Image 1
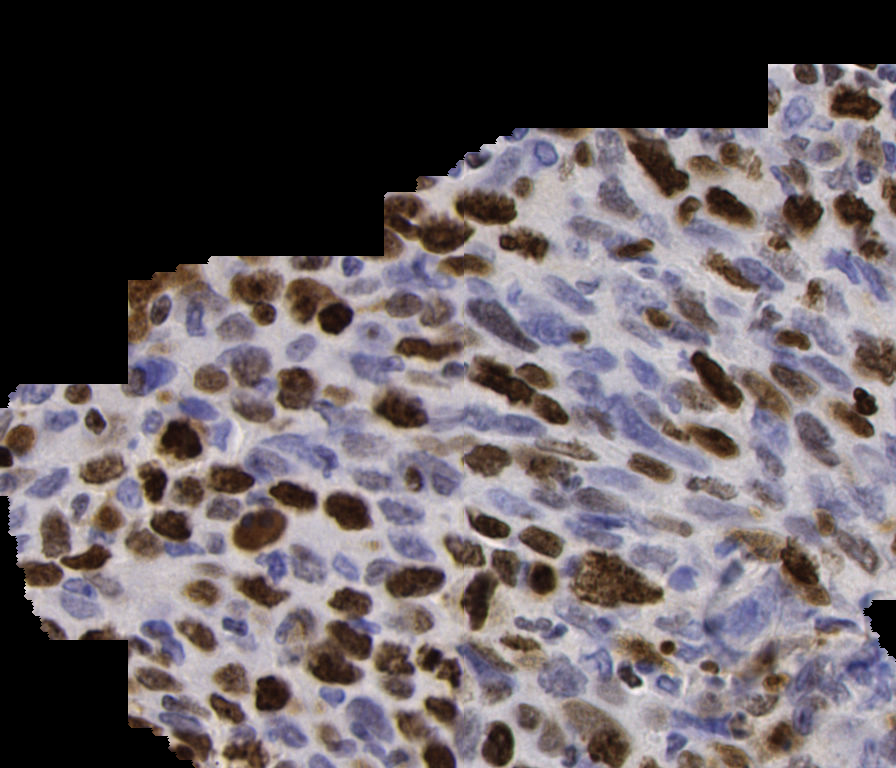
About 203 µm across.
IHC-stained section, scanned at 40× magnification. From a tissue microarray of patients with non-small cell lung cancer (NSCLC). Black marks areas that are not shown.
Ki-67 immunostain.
Tumor.
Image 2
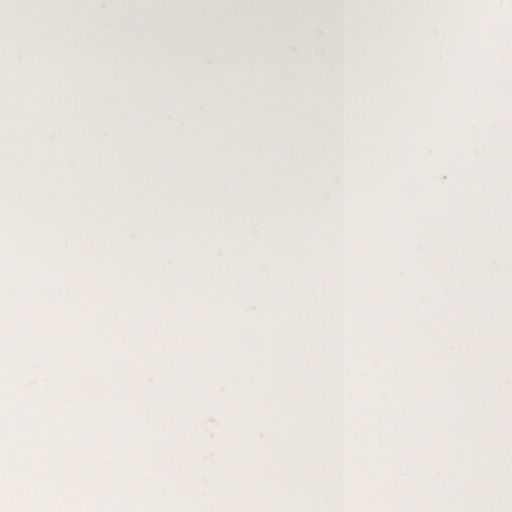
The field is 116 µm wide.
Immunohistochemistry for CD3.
Labeled "background".
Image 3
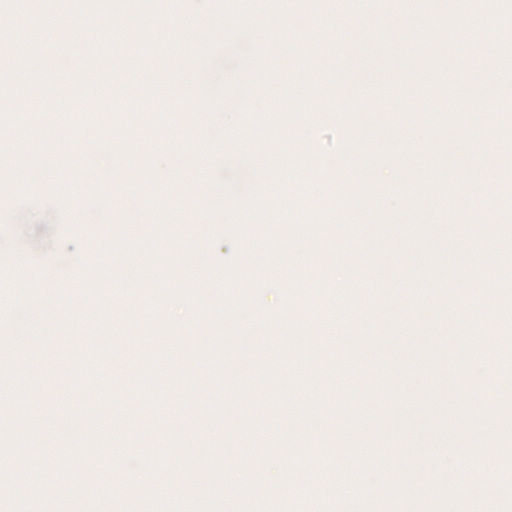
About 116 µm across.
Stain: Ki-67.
Tissue type: background.
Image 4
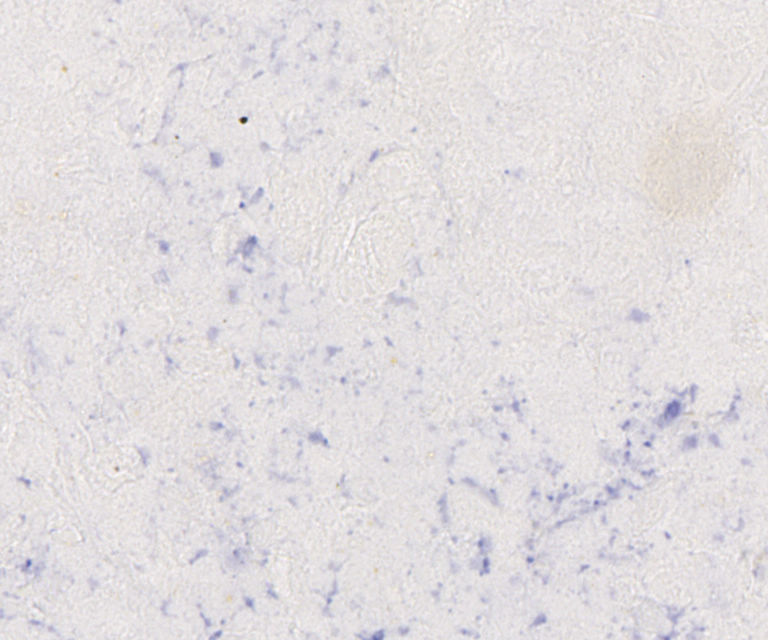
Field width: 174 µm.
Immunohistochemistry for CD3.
The region was marked as necrosis.